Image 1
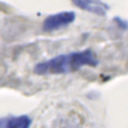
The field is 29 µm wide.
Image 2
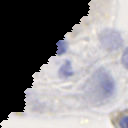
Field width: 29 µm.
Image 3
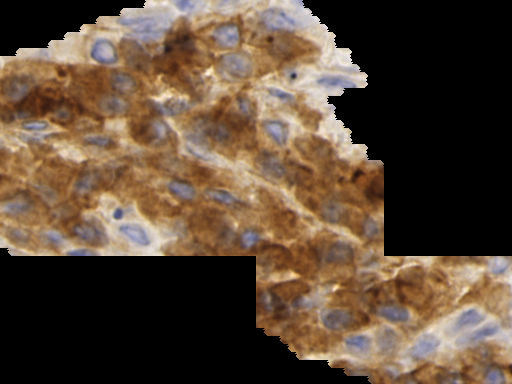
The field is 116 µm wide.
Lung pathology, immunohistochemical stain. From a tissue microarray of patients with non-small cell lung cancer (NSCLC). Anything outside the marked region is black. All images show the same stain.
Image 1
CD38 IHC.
This field shows alveolar tissue.
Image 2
Predominantly alveolar tissue.
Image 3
The field consists mainly of immune cells.